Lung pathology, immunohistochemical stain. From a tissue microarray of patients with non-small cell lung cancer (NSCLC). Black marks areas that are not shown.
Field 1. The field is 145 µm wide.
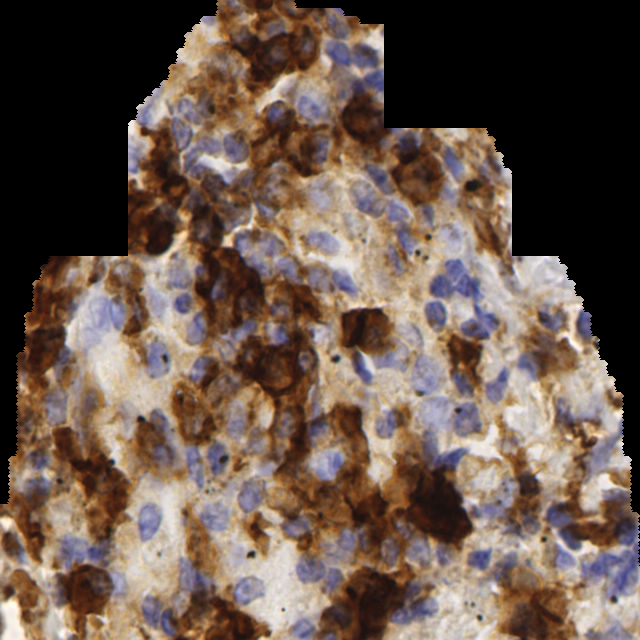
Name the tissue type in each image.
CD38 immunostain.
Immune cells.
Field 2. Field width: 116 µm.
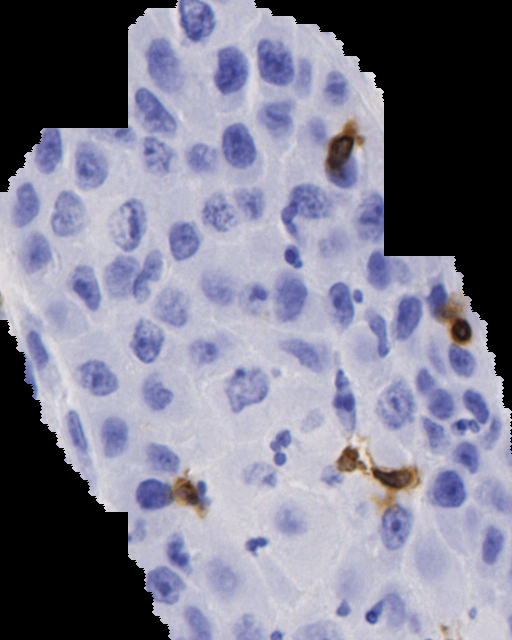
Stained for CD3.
Tumor tissue.